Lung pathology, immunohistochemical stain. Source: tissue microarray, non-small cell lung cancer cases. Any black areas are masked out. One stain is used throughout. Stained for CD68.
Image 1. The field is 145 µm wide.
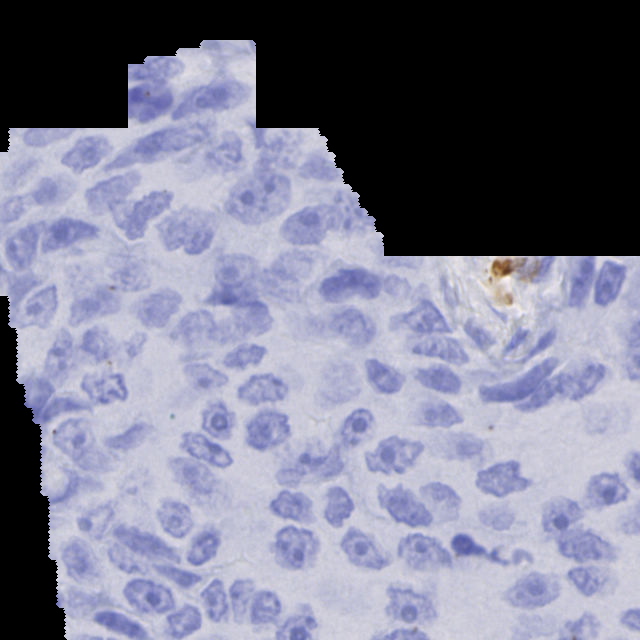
{"tissue": "tumor"}
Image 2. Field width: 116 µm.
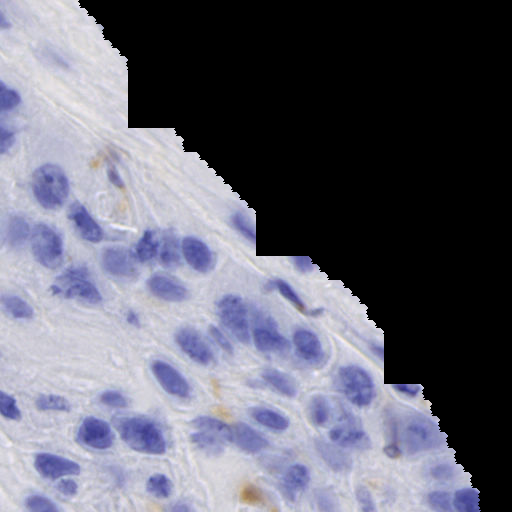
{"tissue": "tumor"}